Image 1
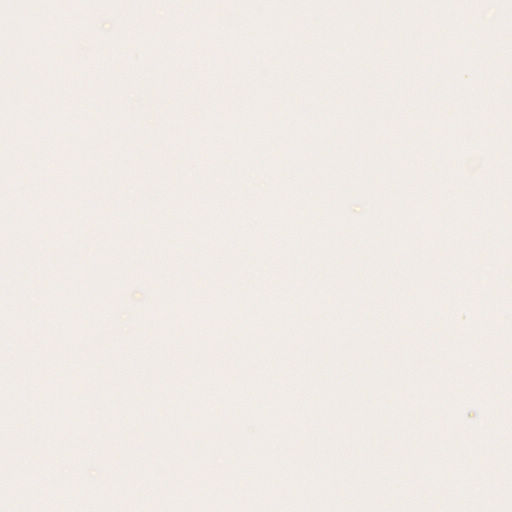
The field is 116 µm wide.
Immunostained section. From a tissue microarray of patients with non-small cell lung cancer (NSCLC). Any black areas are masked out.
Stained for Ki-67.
Tissue type: background.
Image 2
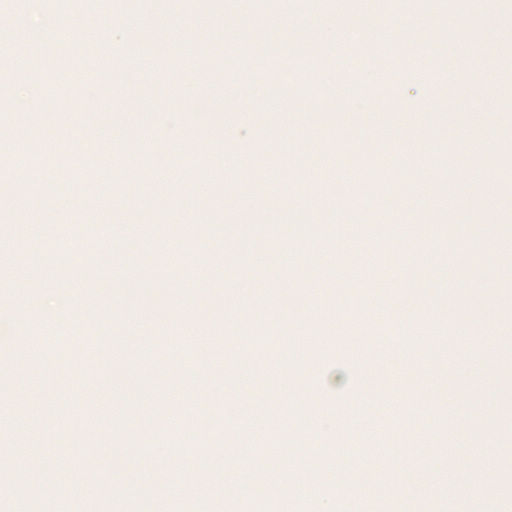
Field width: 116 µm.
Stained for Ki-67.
Labeled "background".
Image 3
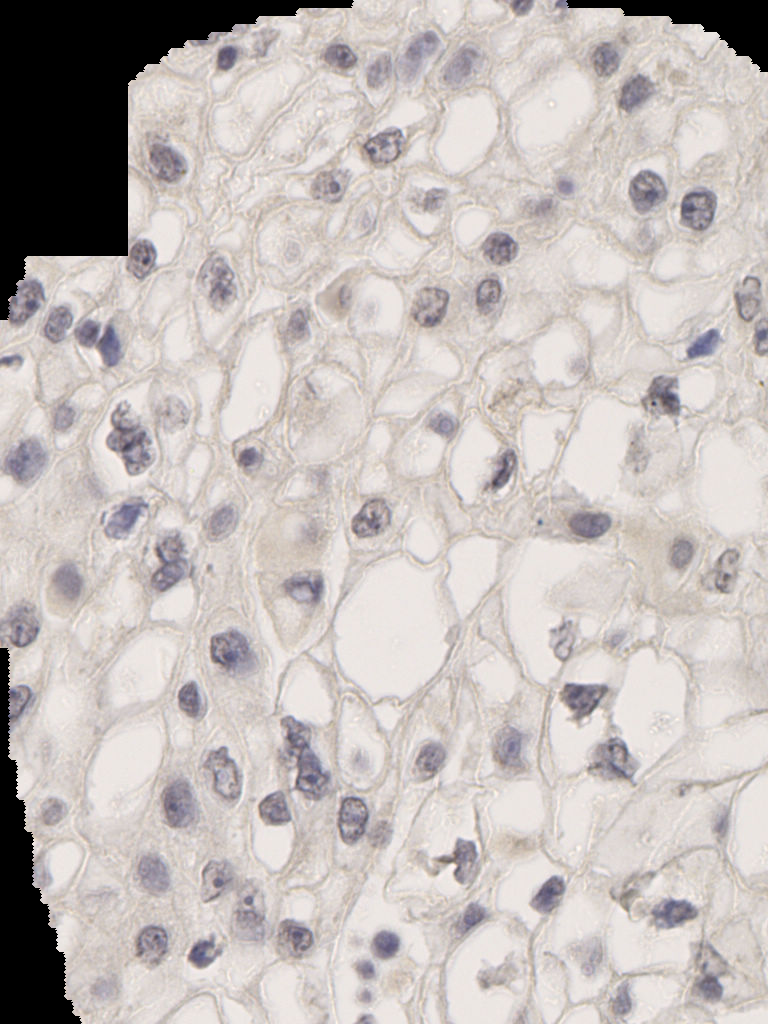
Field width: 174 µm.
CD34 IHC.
Tumor tissue.
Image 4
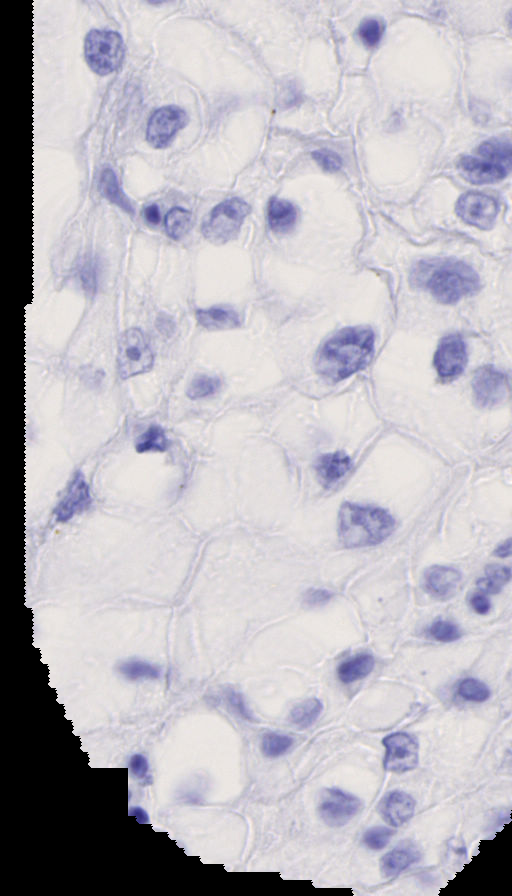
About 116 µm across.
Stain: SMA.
The region was marked as tumor tissue.
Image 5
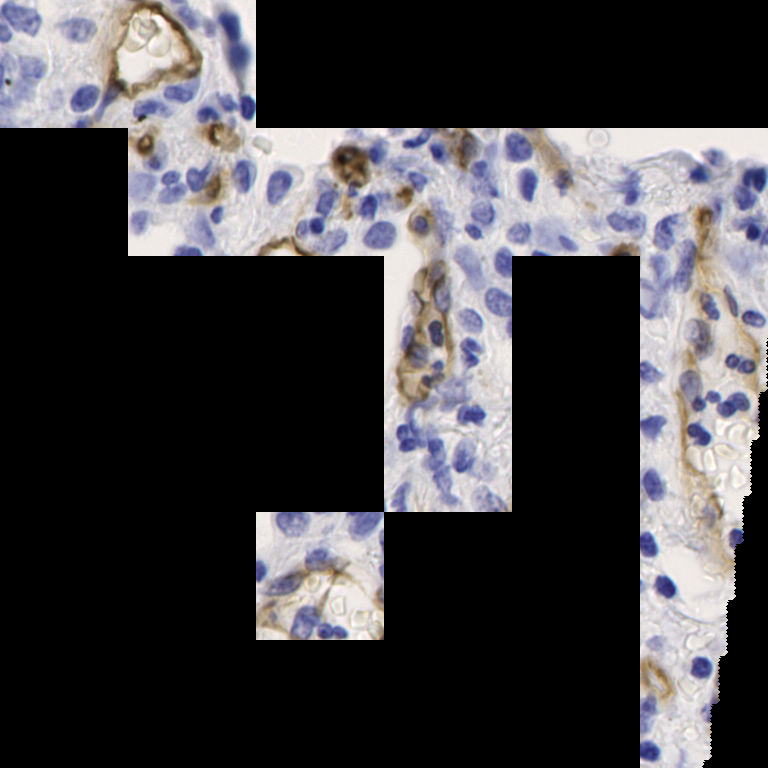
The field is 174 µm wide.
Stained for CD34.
Predominantly alveolar tissue.
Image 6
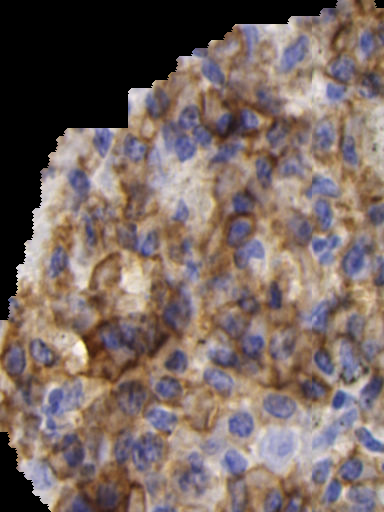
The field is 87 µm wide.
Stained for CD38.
This field shows immune cells.